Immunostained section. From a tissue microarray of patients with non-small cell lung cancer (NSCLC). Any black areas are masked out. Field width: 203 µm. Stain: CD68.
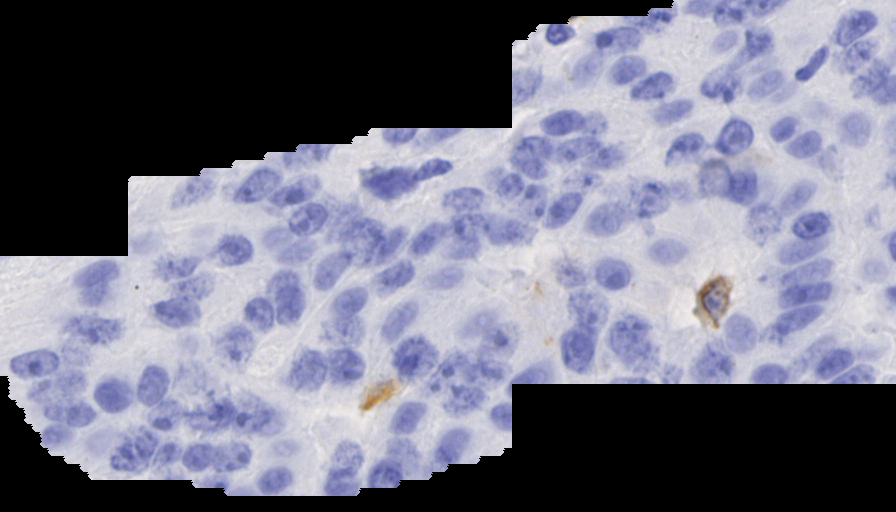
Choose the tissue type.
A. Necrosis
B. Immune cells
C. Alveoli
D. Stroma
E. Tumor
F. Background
E. Tumor